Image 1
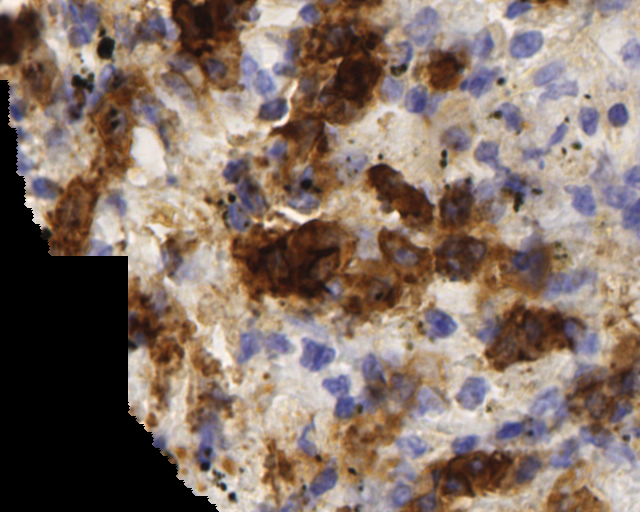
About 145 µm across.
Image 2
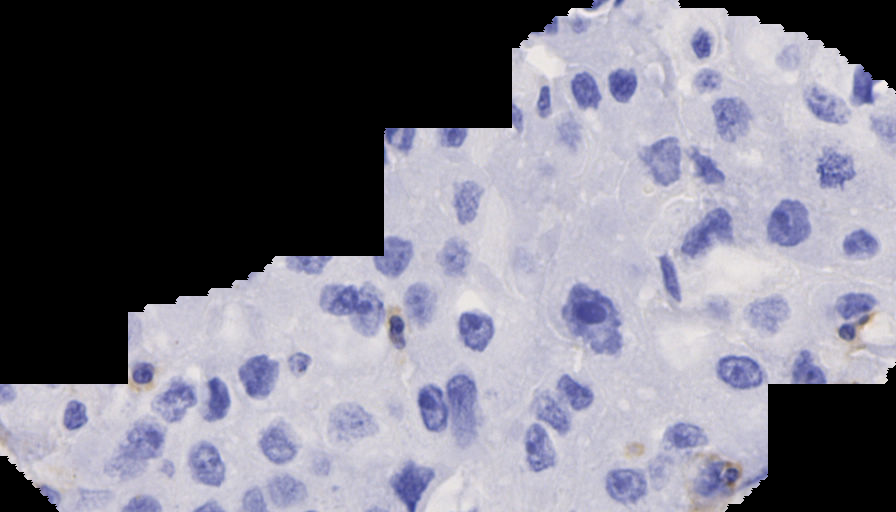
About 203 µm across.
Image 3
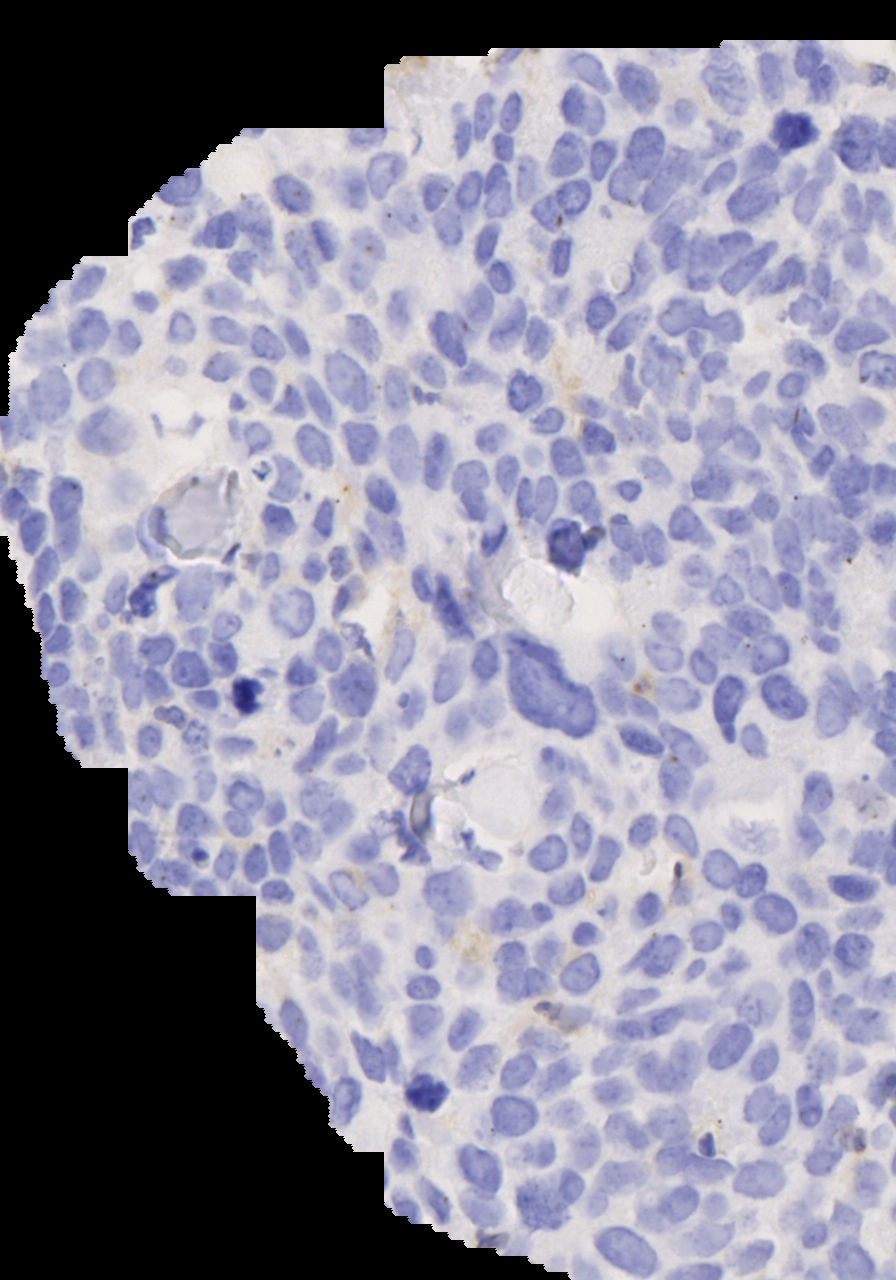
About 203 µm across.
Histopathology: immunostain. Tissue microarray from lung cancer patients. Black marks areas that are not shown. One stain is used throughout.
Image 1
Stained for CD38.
{"tissue": "immune cells"}
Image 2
{"tissue": "tumor"}
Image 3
{"tissue": "tumor"}